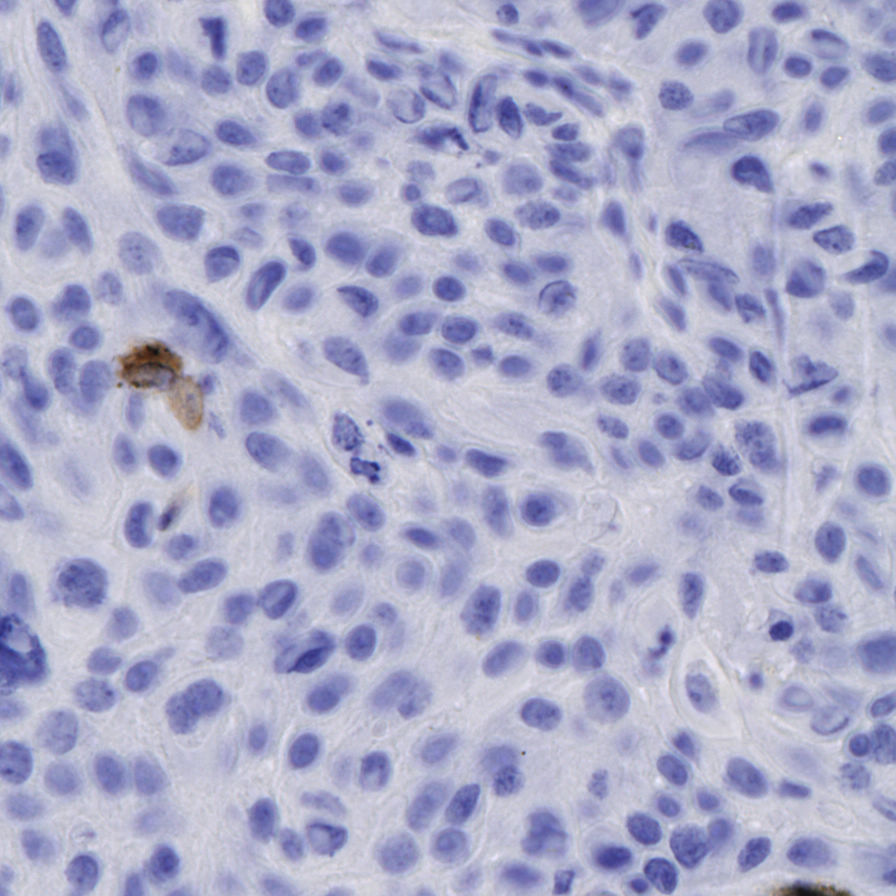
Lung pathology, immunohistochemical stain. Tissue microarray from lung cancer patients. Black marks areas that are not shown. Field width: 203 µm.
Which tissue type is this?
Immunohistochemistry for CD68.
Tumor tissue.